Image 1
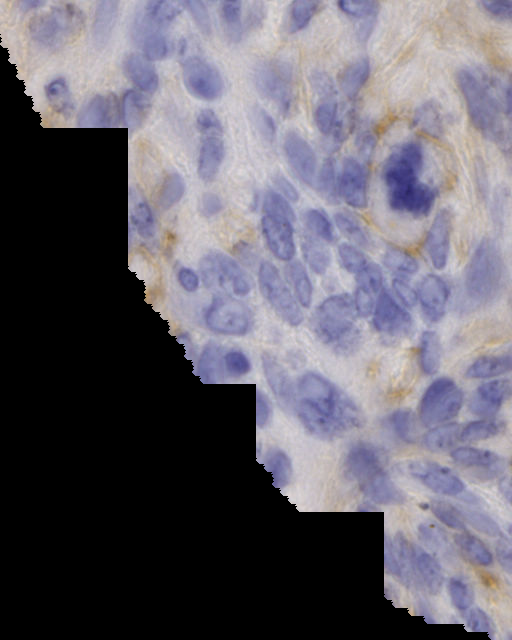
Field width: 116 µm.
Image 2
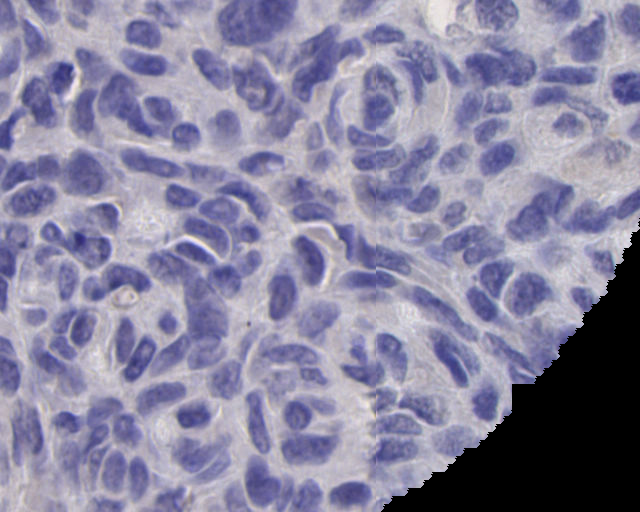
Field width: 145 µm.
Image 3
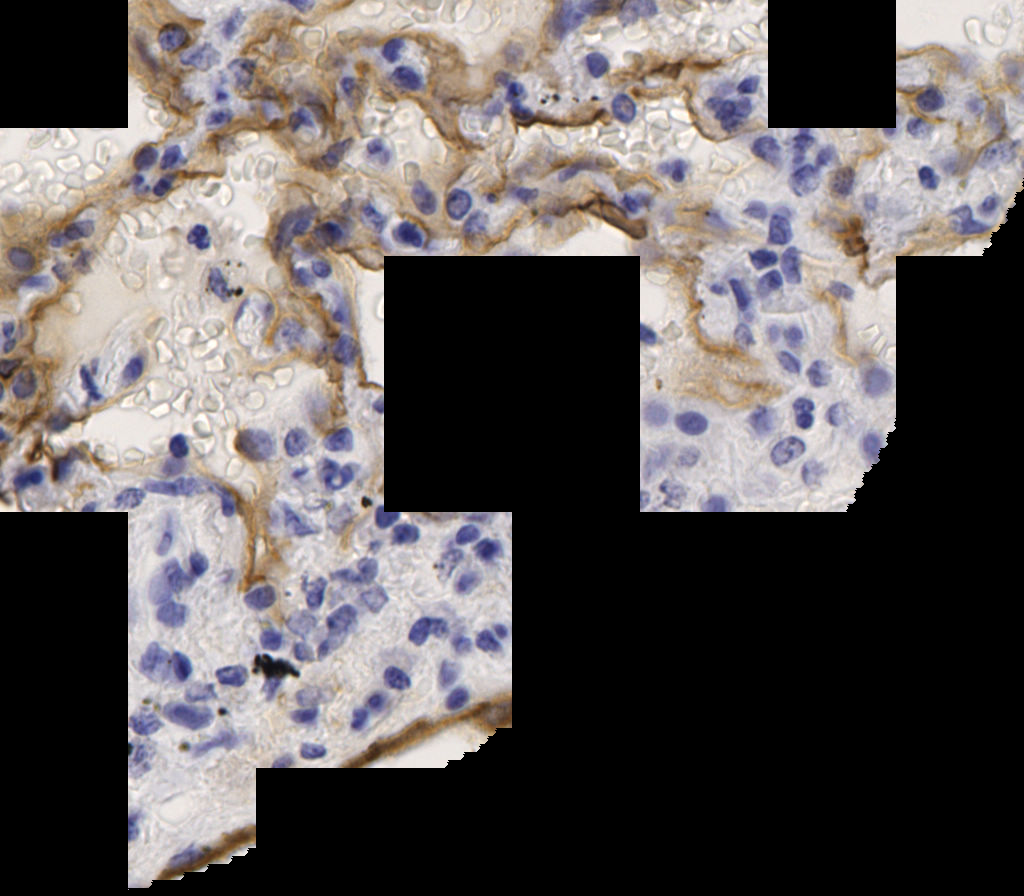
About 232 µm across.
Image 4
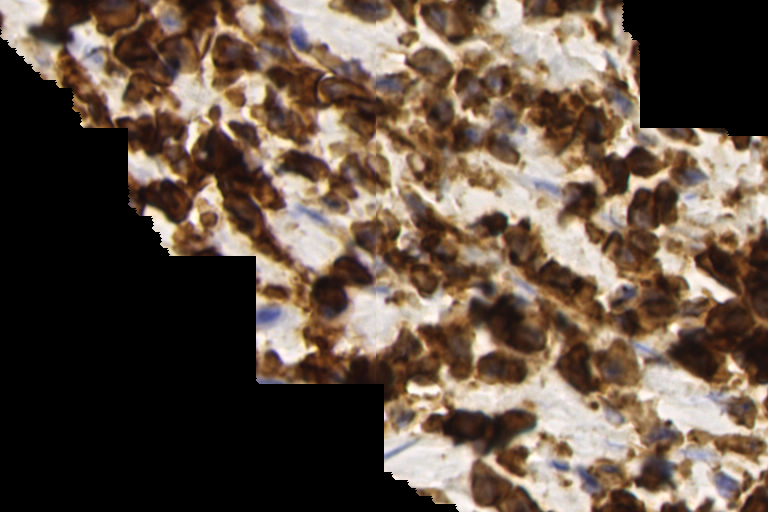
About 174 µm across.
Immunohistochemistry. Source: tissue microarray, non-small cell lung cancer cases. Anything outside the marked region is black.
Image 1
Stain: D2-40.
Tissue type: tumor tissue.
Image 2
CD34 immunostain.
This field shows tumor tissue.
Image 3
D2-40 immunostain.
Alveolar tissue.
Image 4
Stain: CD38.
The region was marked as immune cells.